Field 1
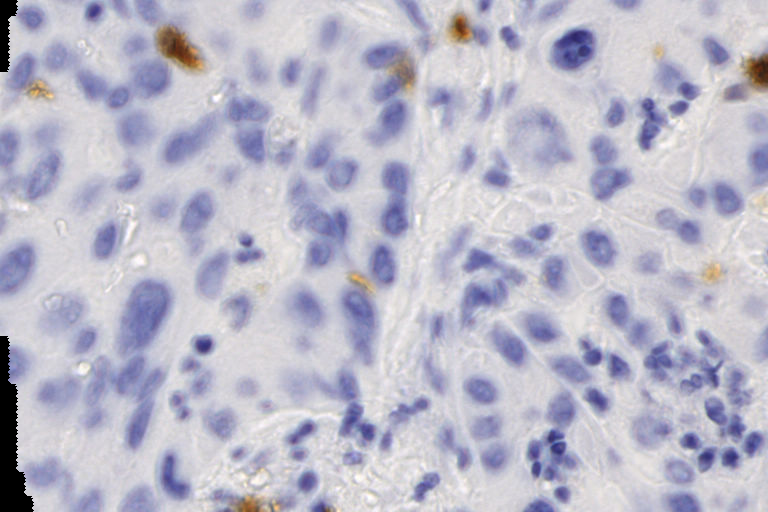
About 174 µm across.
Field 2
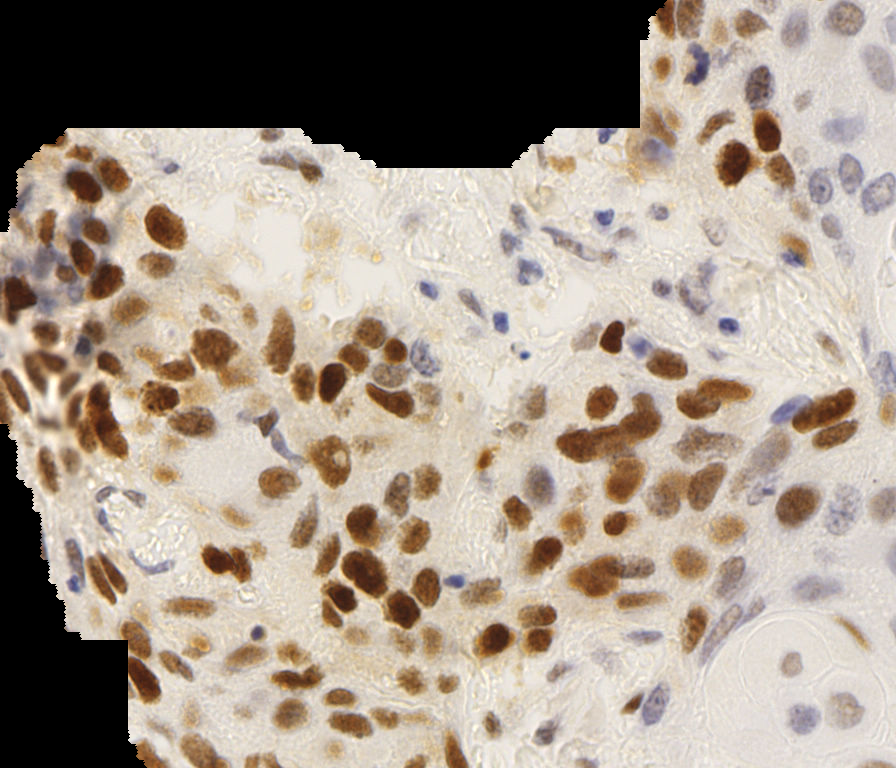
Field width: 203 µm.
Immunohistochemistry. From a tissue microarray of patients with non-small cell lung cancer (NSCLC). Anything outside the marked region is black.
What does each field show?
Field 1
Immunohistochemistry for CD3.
Tumor tissue.
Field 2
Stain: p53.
Tumor tissue.